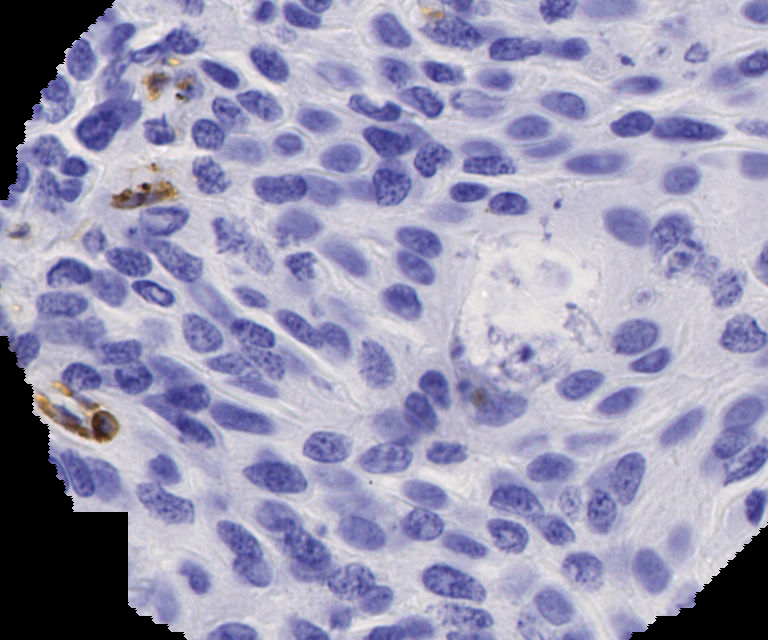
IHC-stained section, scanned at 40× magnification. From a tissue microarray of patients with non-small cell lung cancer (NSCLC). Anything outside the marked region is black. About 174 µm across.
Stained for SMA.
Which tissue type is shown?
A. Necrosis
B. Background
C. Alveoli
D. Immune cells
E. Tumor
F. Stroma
E. Tumor